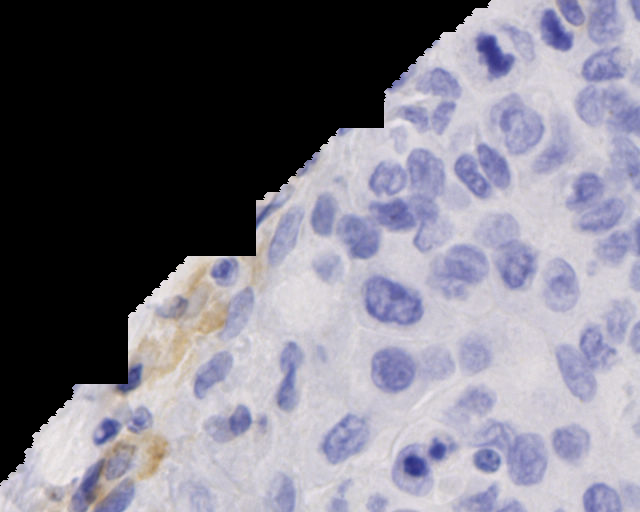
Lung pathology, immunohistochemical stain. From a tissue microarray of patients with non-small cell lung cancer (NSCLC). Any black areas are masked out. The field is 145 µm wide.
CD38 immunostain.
Predominantly tumor cells.